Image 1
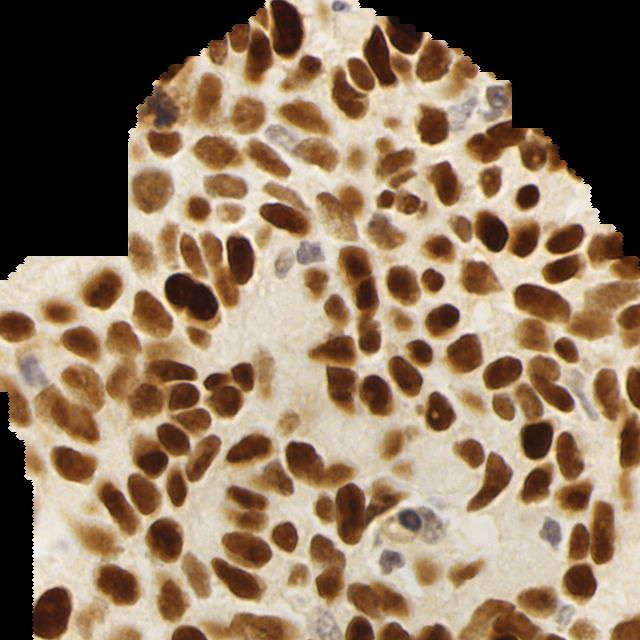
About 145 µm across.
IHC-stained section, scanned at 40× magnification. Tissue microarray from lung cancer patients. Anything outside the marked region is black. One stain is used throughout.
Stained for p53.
Tissue type: tumor cells.
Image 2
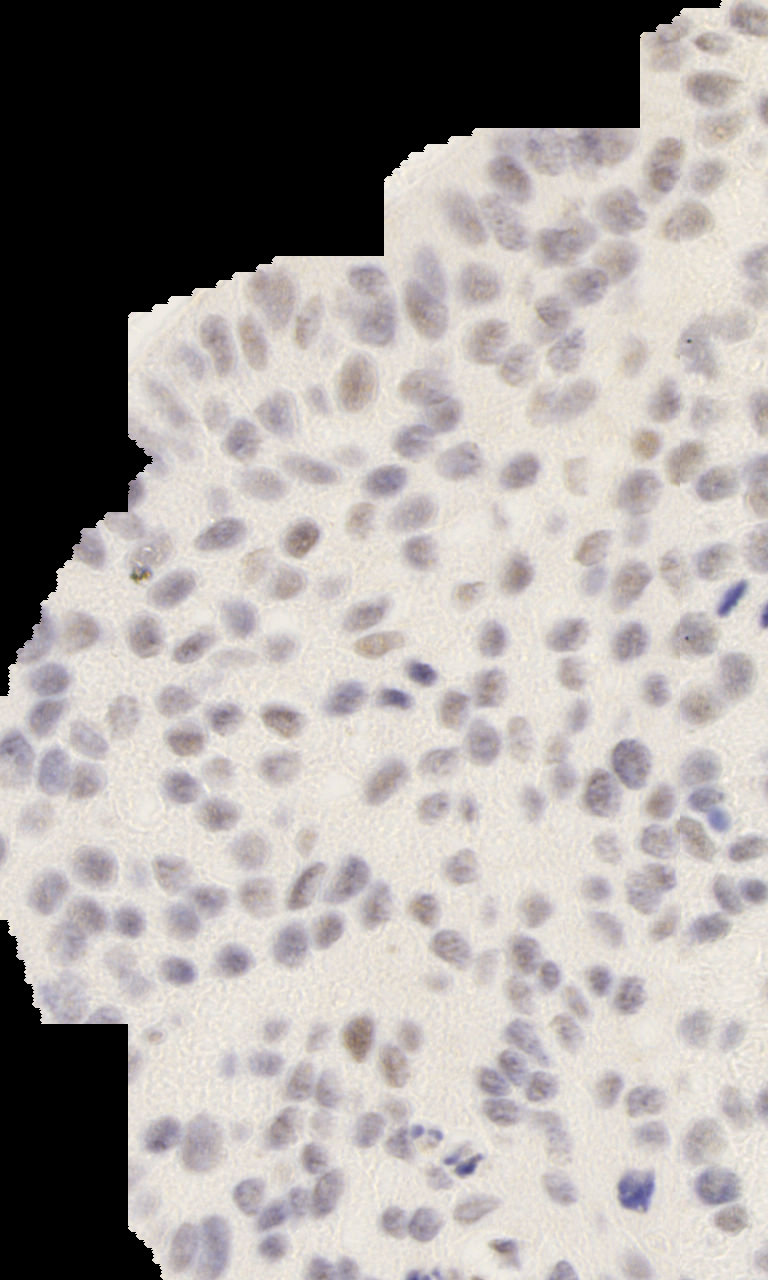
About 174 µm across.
The region was marked as tumor cells.
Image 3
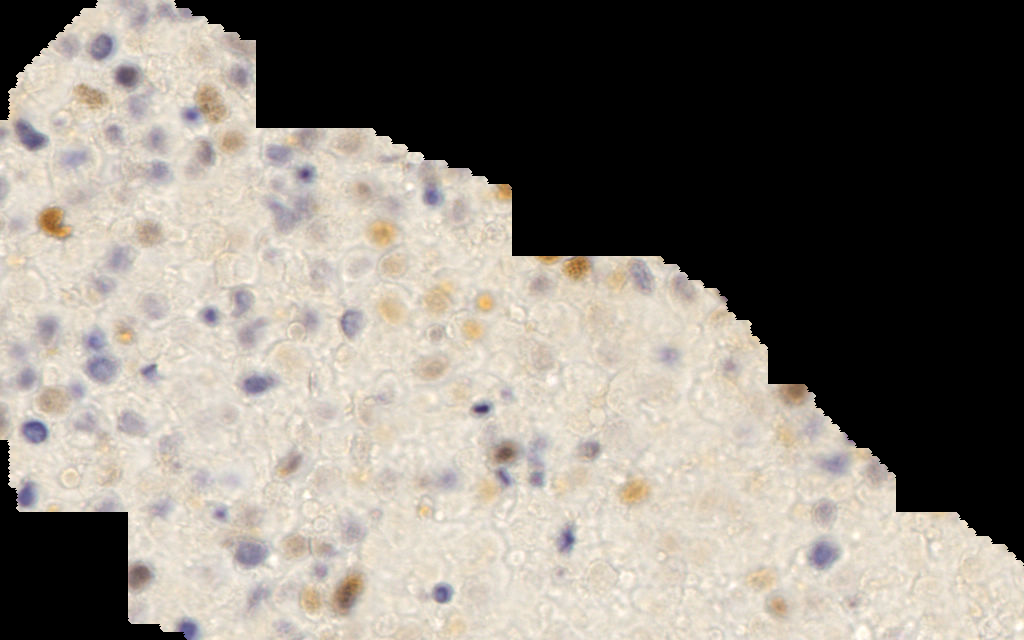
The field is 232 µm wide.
Tissue type: necrosis.
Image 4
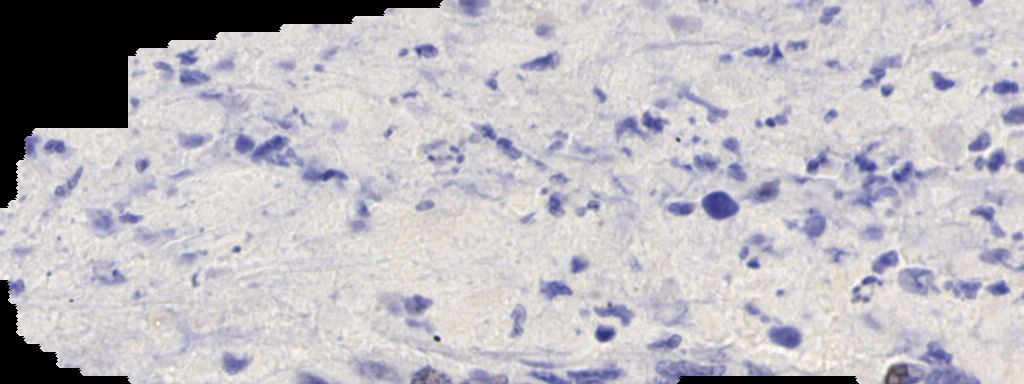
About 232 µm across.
Stroma.